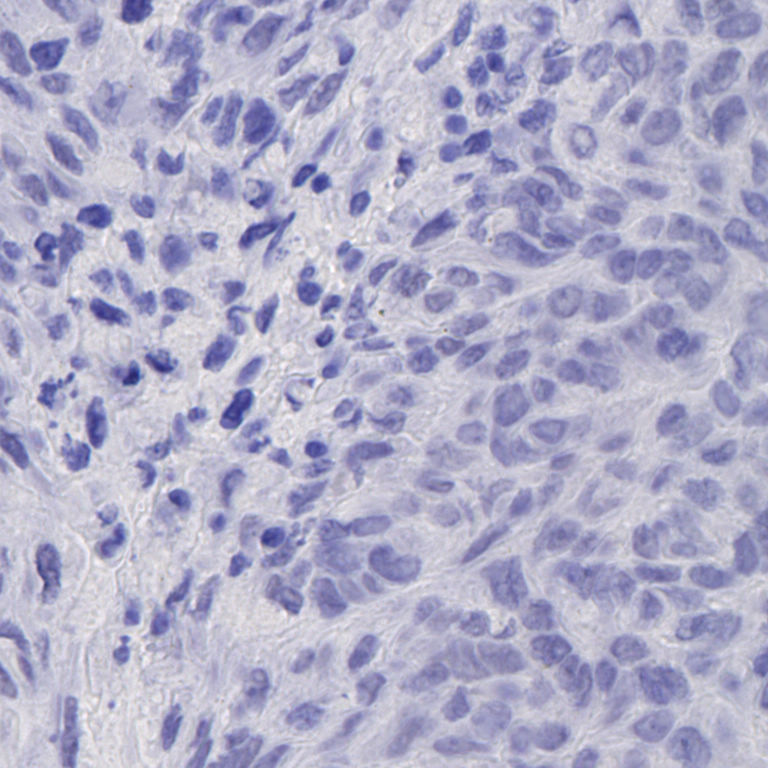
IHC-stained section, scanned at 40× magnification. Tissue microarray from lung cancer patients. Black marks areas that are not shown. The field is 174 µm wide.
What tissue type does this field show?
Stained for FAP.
Tumor tissue.